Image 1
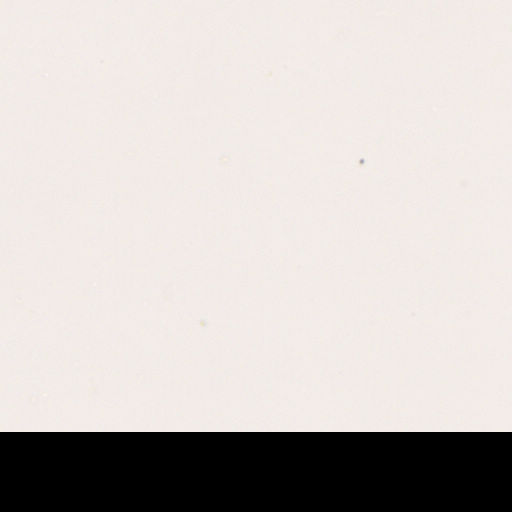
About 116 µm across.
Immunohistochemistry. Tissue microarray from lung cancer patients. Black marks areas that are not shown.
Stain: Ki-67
Tissue: background
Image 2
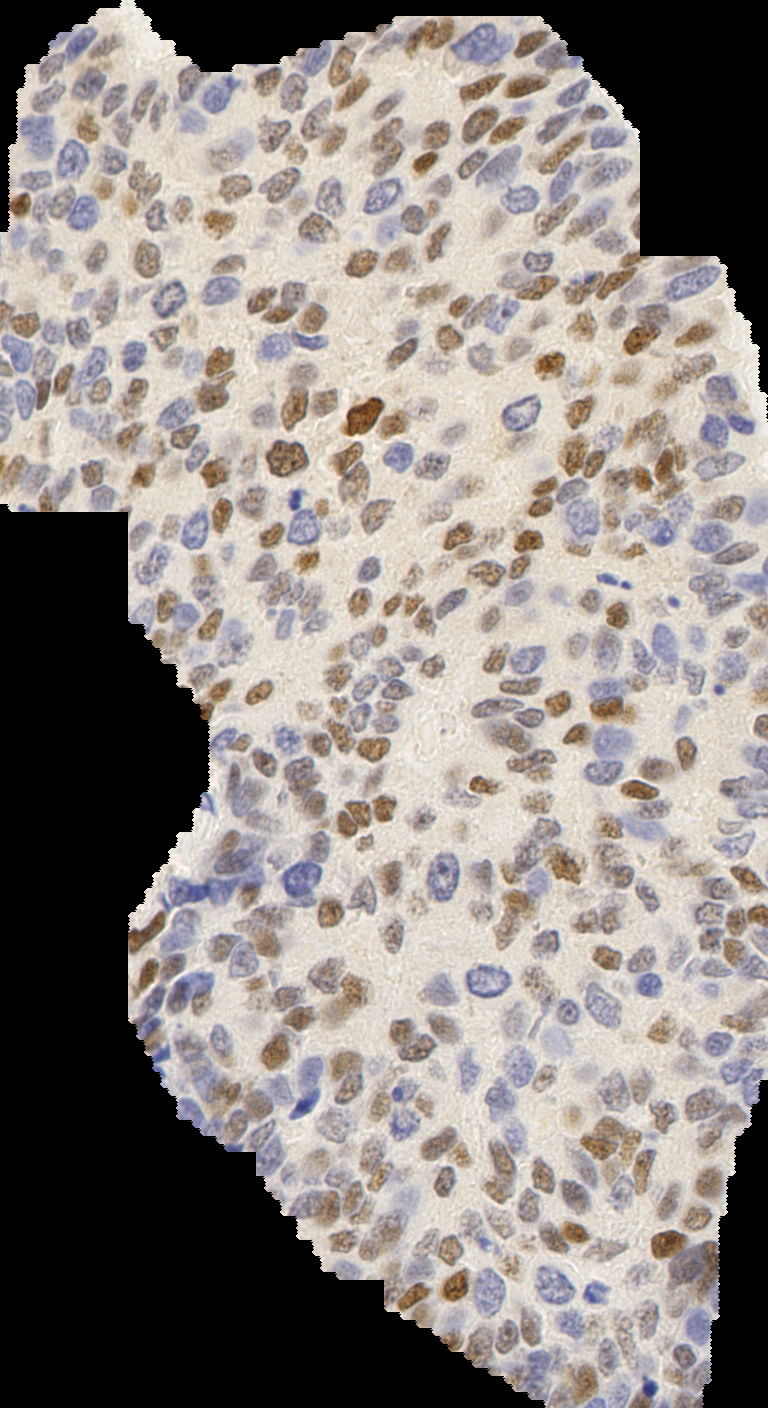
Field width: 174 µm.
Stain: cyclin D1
Tissue: tumor
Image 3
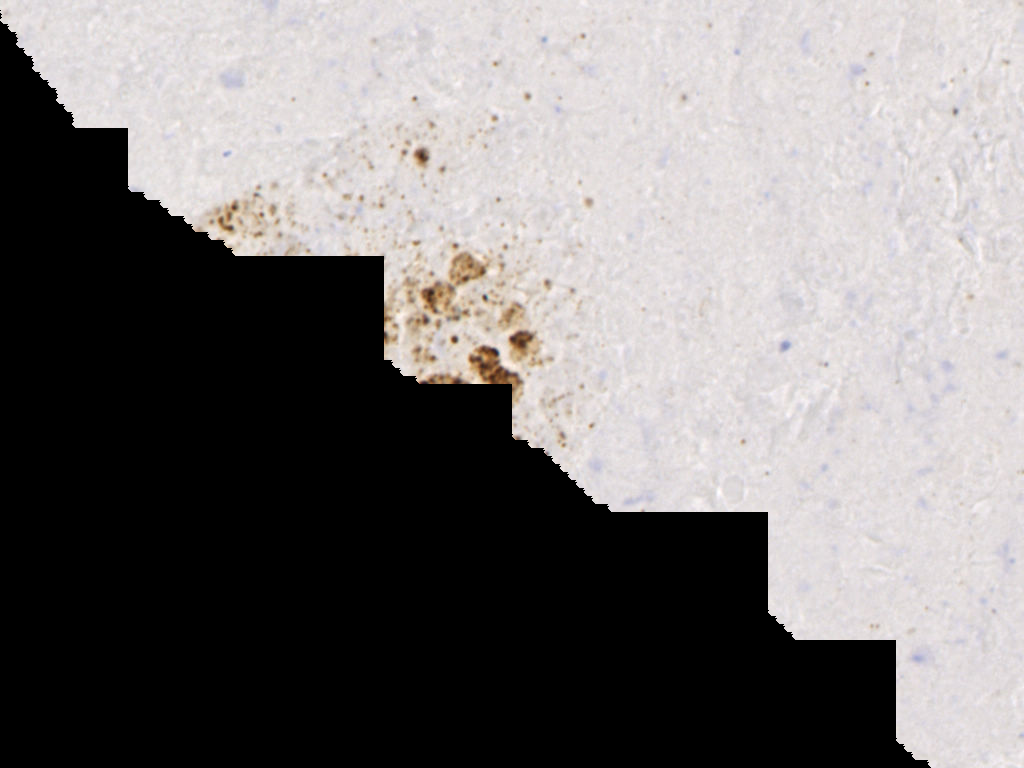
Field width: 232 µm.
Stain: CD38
Tissue: necrosis
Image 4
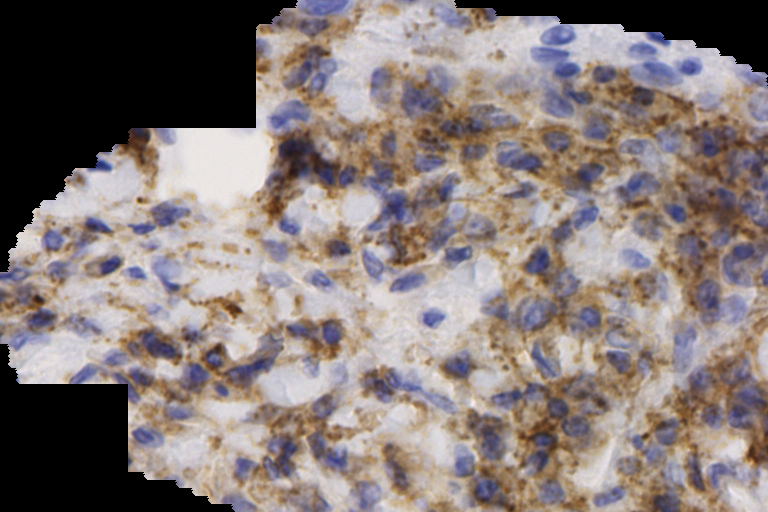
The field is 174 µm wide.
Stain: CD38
Tissue: immune cells